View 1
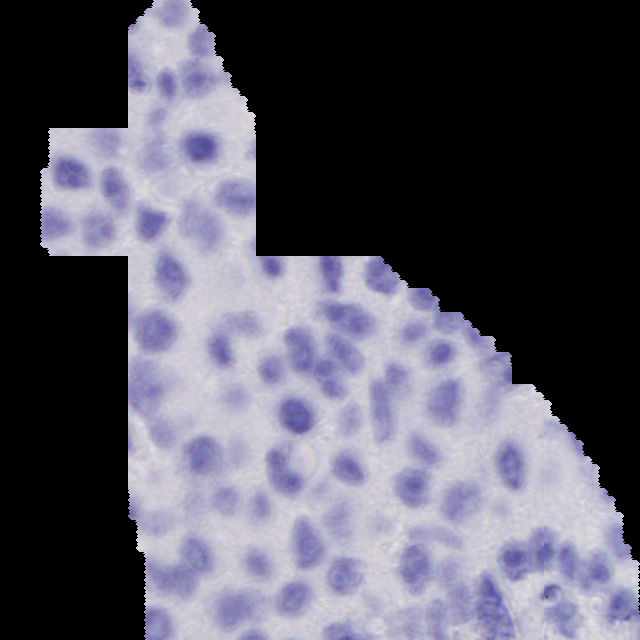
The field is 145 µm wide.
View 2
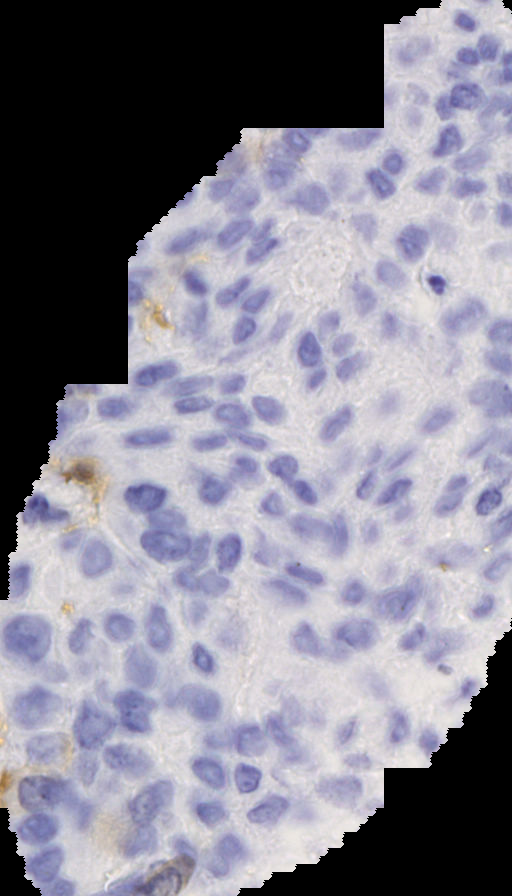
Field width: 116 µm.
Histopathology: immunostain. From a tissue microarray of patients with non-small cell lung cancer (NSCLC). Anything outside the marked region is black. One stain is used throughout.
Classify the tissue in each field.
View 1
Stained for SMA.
Tumor tissue.
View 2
Tumor tissue.